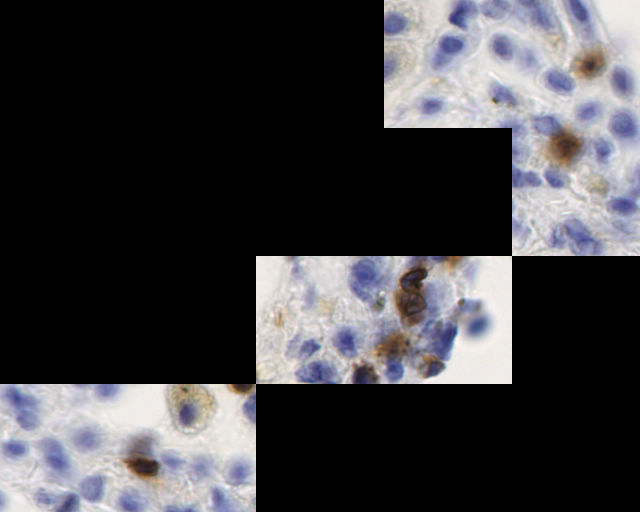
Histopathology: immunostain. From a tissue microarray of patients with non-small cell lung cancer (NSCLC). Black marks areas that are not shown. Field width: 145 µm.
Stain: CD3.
This field shows alveoli.